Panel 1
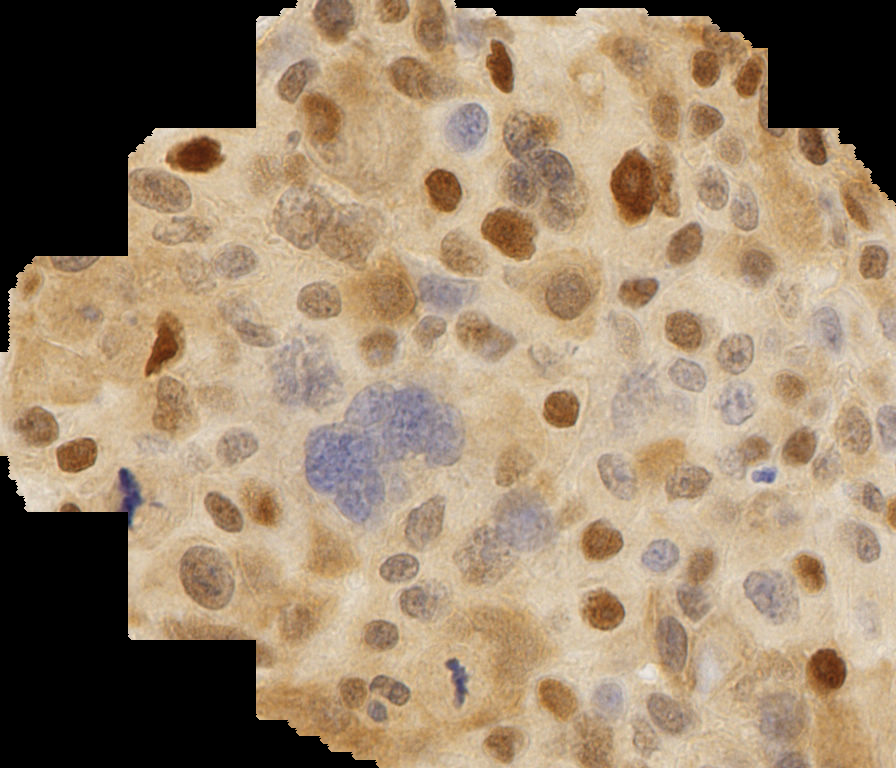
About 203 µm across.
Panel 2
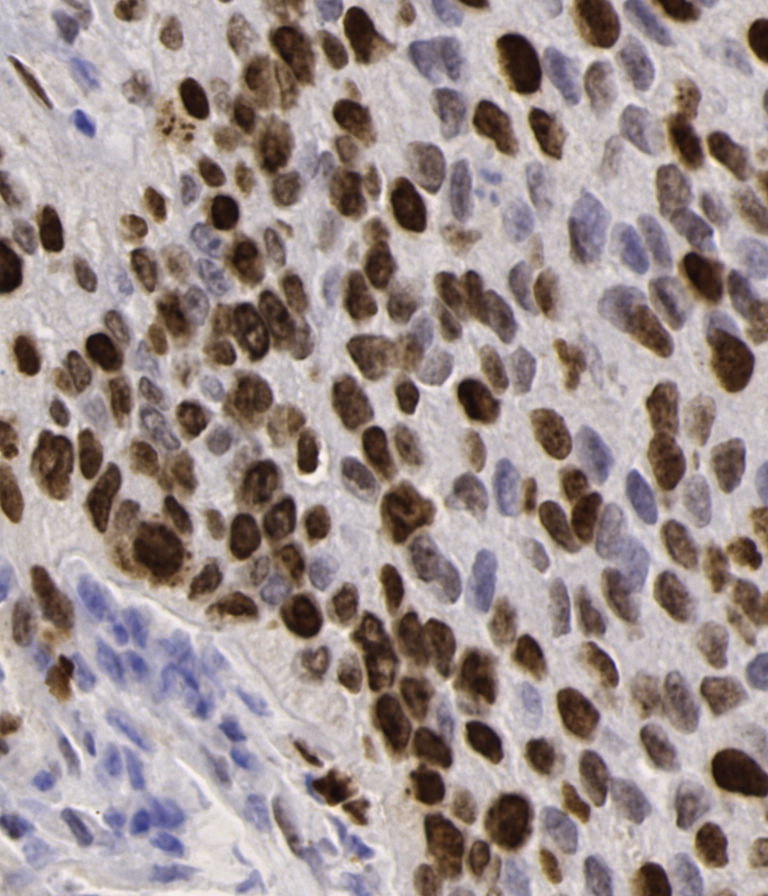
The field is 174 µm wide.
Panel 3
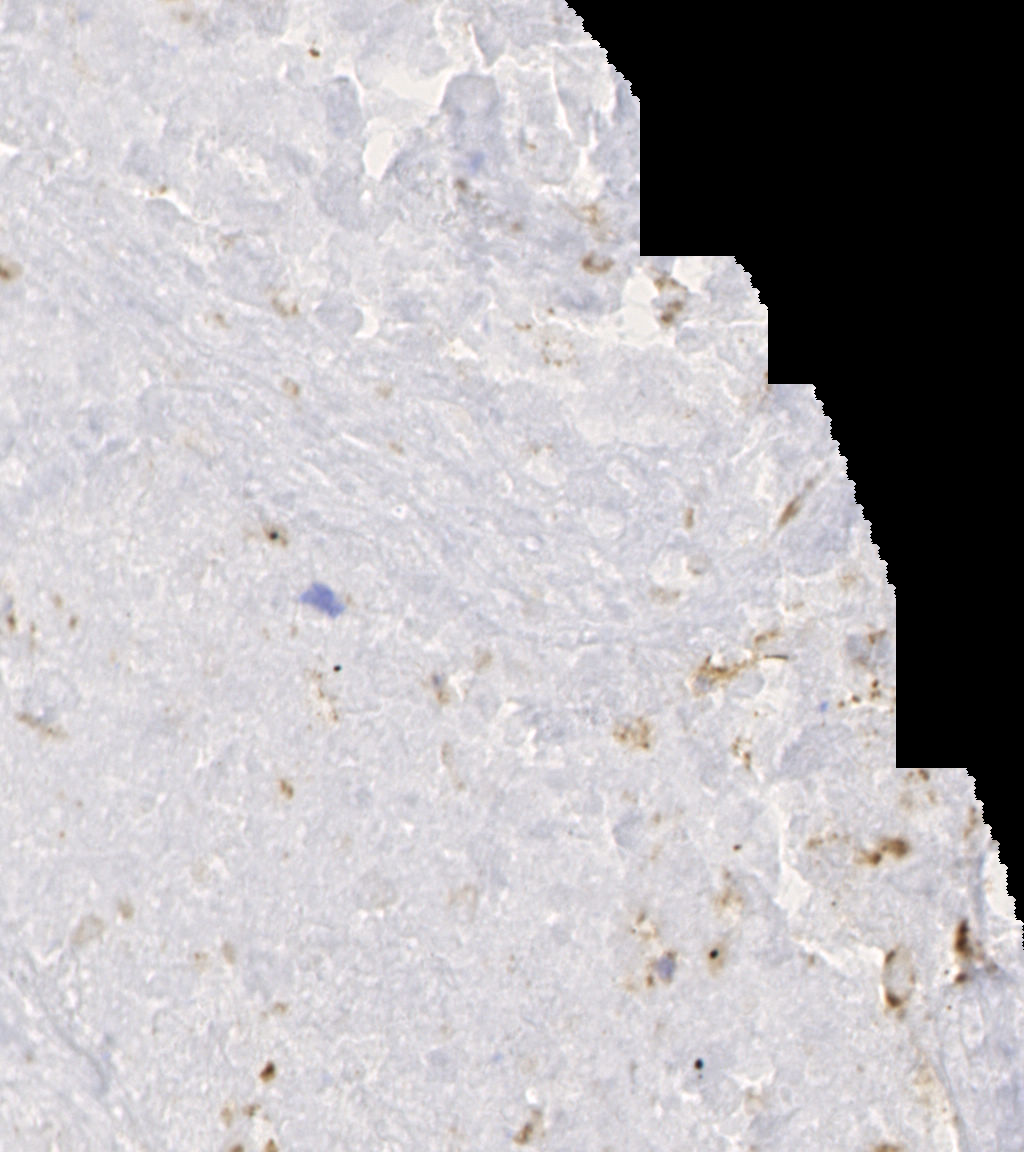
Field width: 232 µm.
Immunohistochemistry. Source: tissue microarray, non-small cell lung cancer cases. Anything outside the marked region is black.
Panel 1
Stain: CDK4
Tissue: tumor
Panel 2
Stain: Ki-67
Tissue: tumor
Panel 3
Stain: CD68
Tissue: necrosis